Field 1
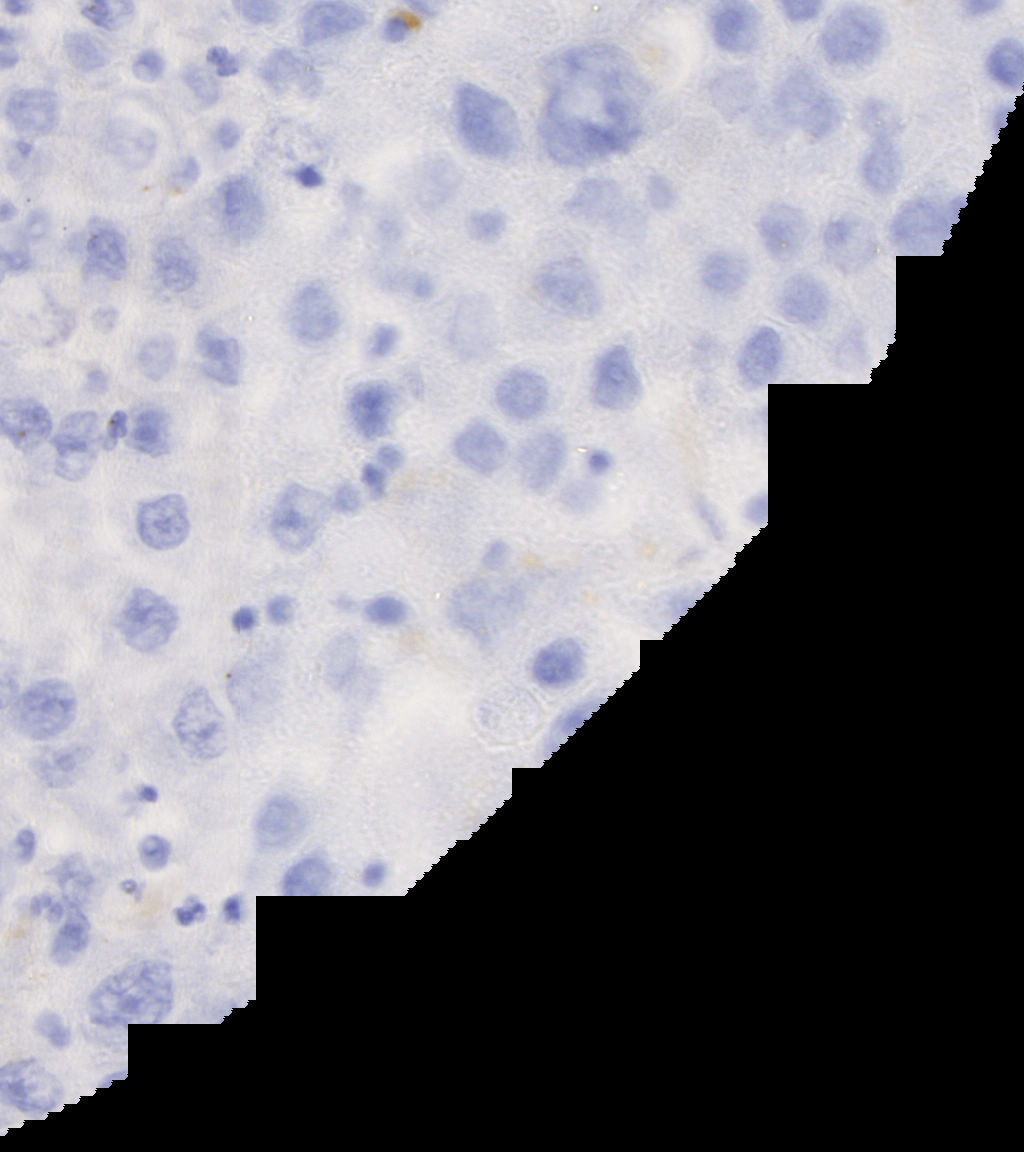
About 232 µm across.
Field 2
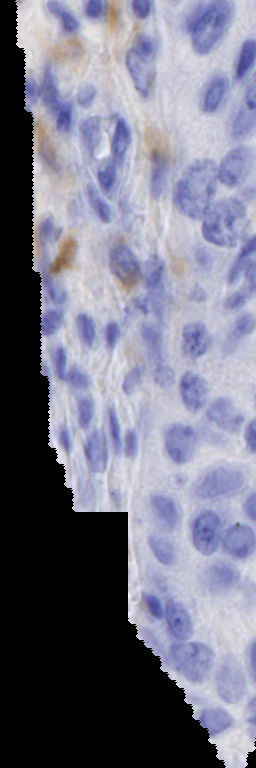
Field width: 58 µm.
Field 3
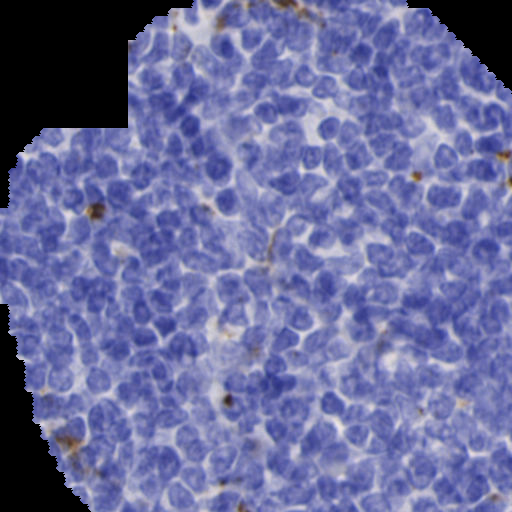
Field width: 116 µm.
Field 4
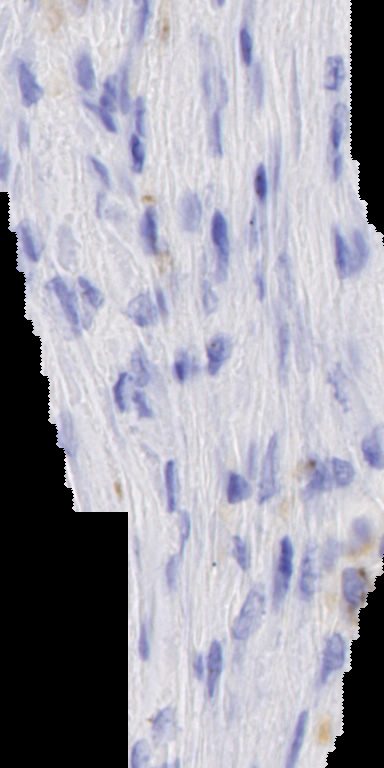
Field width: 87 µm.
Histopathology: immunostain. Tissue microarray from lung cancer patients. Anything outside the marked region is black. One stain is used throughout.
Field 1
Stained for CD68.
Predominantly tumor.
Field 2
This field shows tumor.
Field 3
The field consists mainly of immune cells.
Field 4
Predominantly stromal tissue.